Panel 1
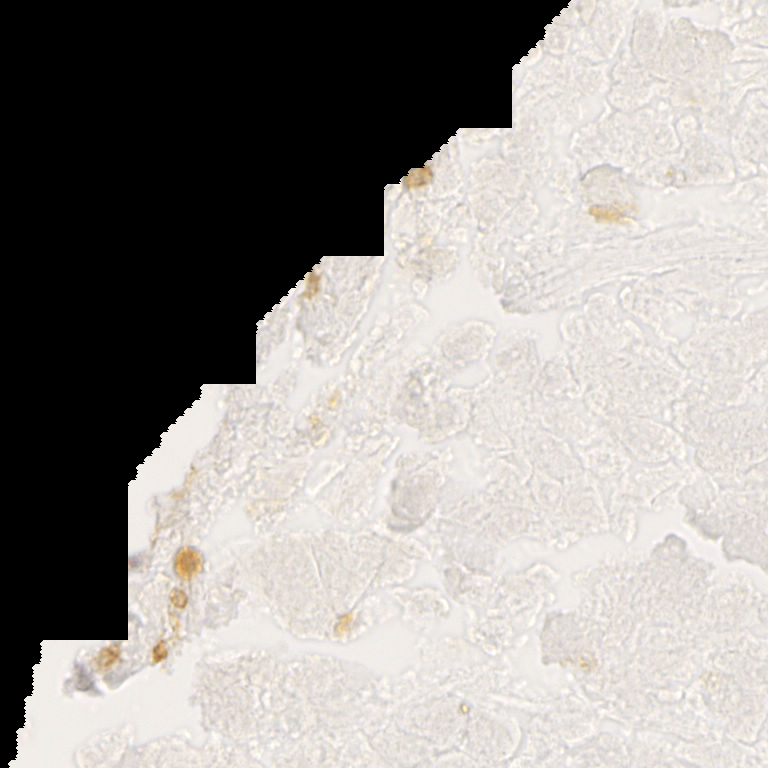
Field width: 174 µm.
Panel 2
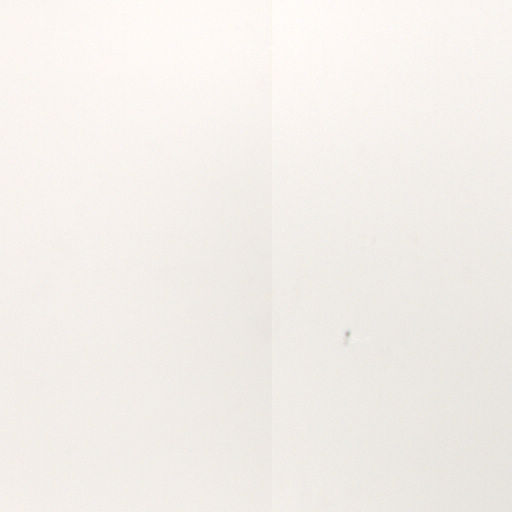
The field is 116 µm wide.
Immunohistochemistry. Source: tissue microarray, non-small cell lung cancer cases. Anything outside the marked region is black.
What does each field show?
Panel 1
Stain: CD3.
Necrotic tissue.
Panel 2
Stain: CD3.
Background.